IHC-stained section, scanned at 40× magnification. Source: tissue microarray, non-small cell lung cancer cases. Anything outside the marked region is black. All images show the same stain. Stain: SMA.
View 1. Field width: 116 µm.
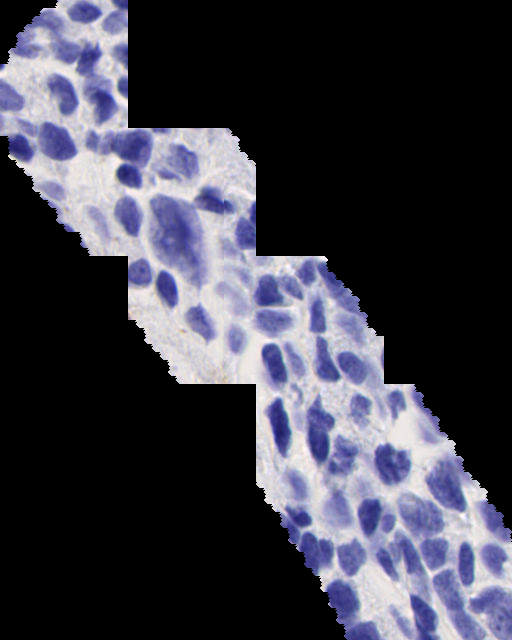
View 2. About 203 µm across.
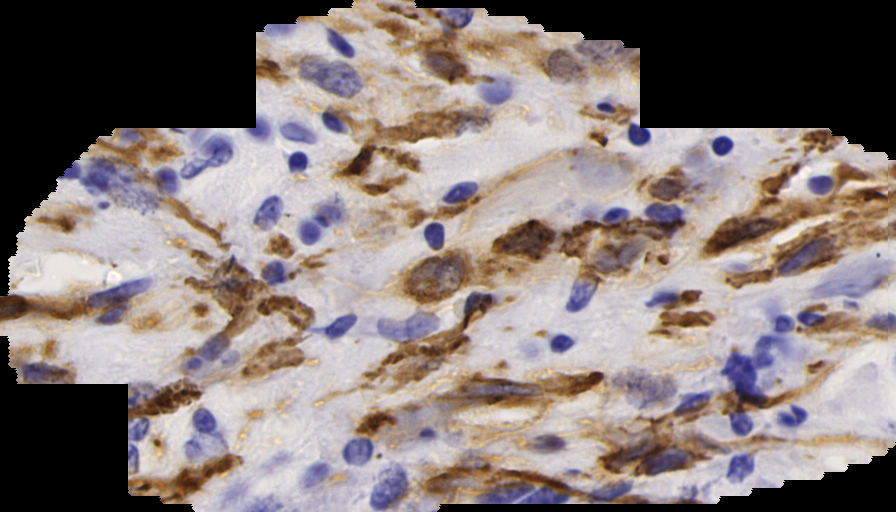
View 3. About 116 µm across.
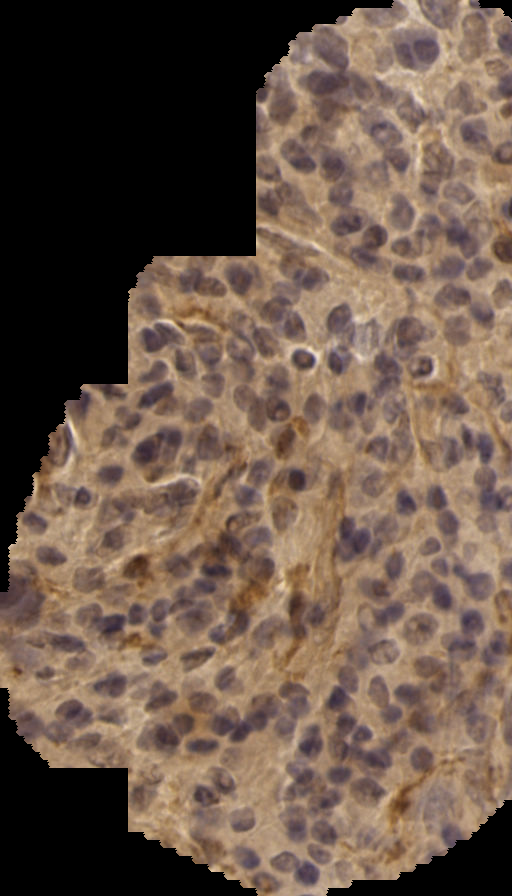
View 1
Tissue: tumor
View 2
Tissue: stroma
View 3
Tissue: immune cells